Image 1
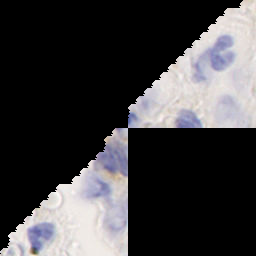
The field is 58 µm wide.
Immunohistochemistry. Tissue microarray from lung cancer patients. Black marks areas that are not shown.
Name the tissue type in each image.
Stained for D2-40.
Alveolar tissue.
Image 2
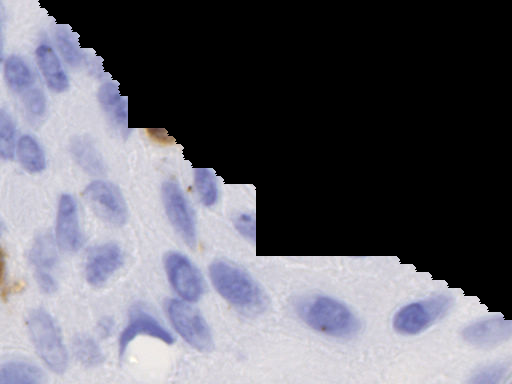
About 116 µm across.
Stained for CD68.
Tumor cells.
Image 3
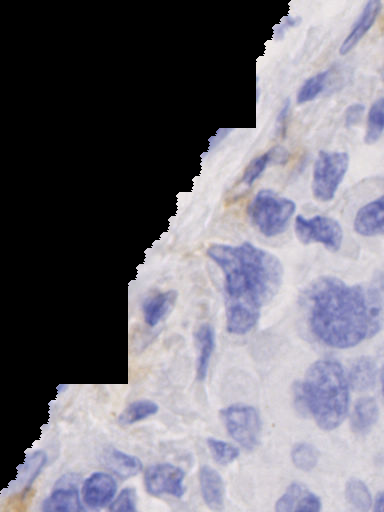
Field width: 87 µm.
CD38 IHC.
Tumor cells.